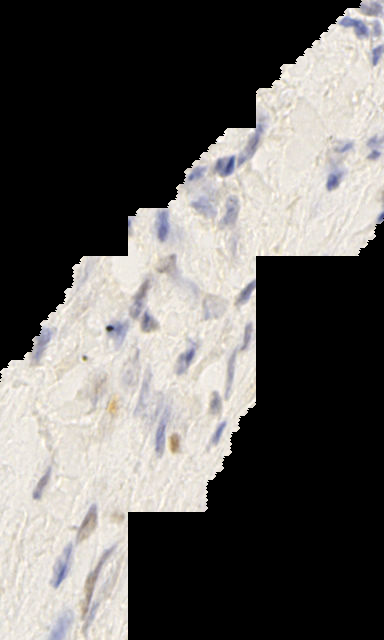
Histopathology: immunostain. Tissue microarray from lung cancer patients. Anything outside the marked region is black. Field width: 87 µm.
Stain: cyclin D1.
Stroma.